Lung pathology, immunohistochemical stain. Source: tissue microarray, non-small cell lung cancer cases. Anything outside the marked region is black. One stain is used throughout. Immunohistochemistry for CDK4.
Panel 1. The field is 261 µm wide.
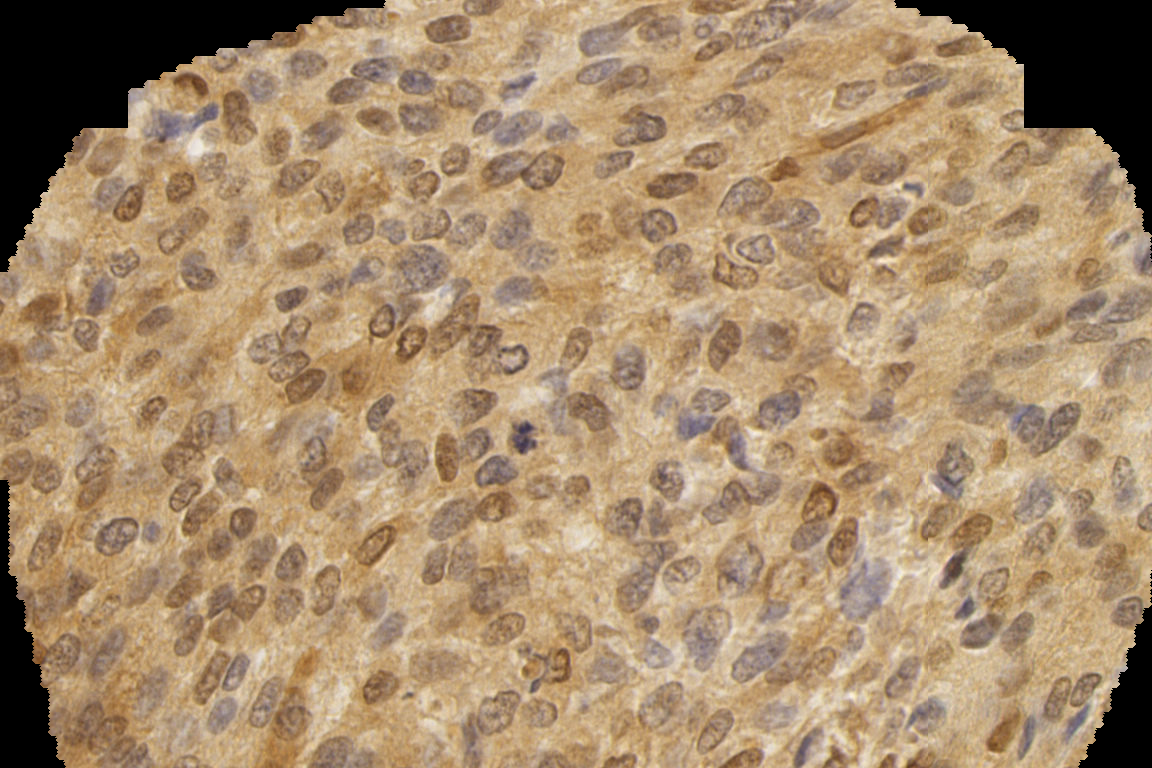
Tissue type: tumor.
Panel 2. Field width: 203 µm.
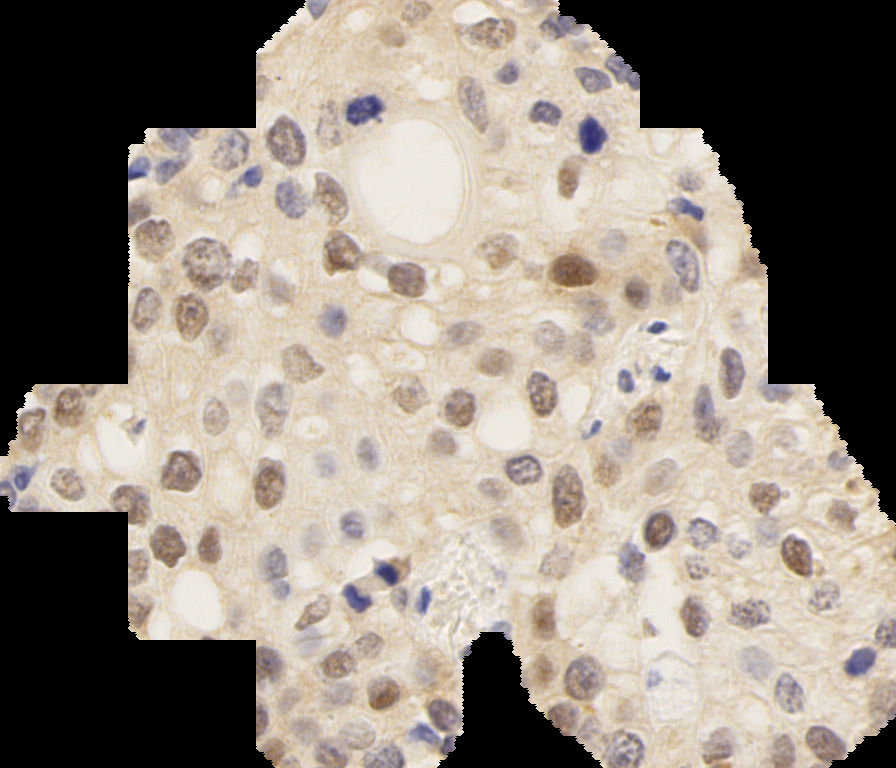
Predominantly tumor.